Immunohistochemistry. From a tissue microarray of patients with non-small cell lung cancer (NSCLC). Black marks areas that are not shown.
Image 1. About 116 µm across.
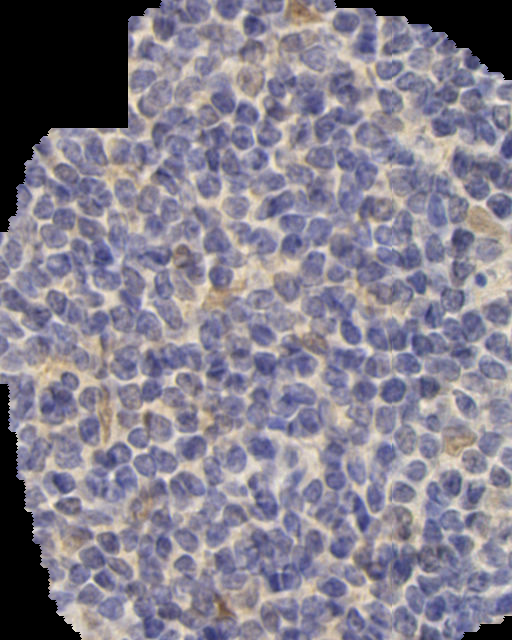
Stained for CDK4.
This field shows immune cells.
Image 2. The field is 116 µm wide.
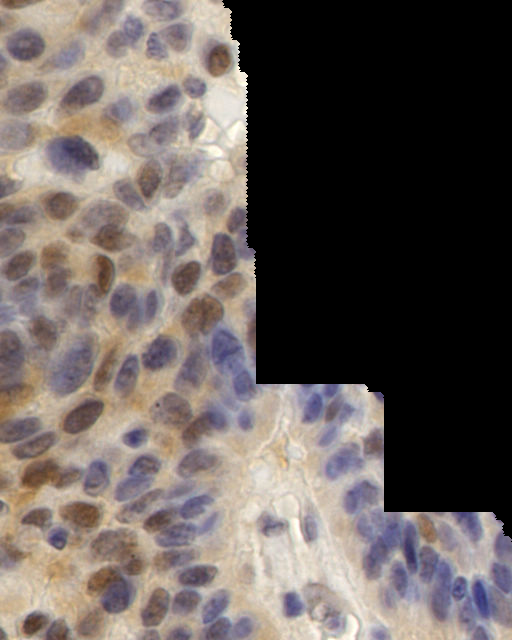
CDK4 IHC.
Tissue type: tumor.
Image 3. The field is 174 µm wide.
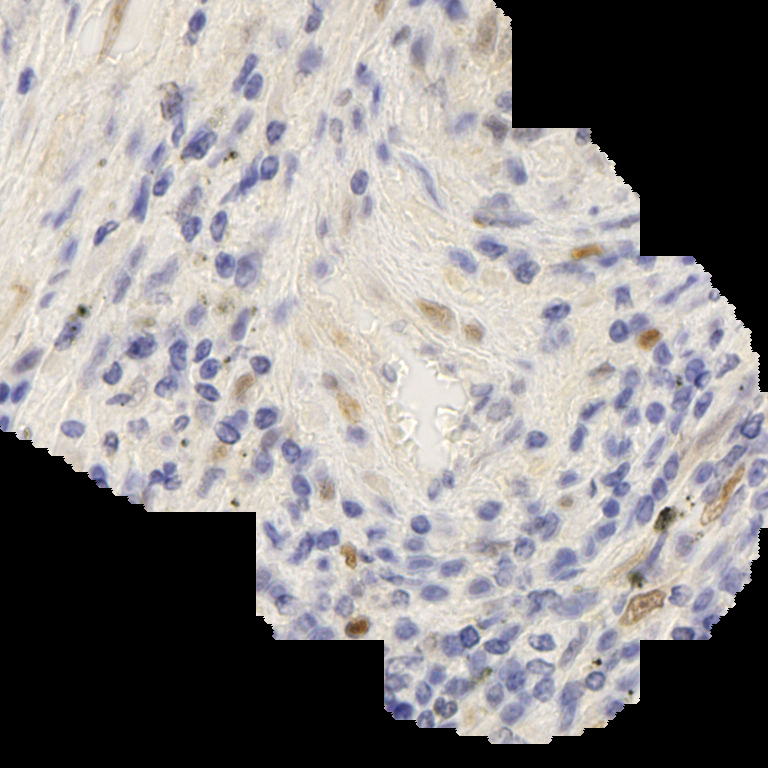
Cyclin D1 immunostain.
The region was marked as stroma.
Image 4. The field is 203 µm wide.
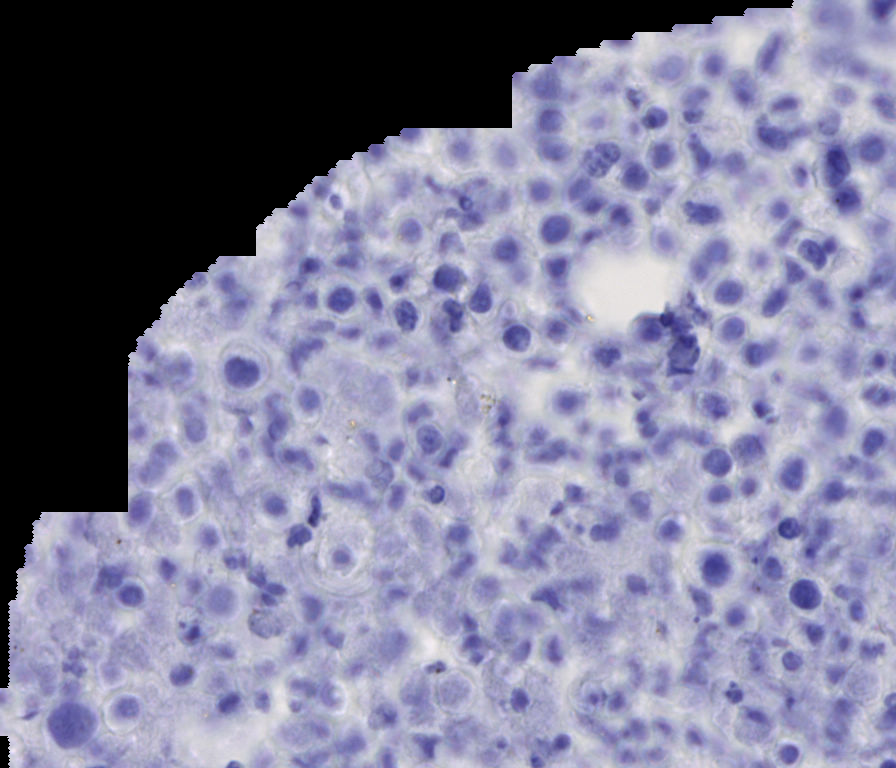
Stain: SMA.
This field shows tumor.
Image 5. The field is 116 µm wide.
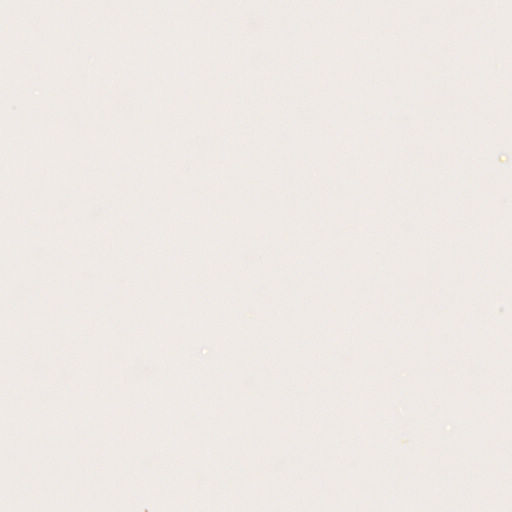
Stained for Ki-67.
Tissue type: background.
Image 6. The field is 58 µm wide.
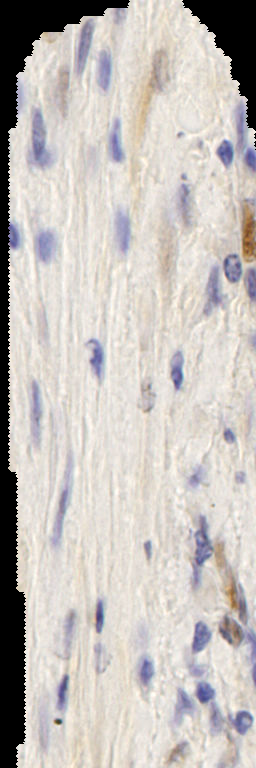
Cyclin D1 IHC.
The region was marked as stroma.